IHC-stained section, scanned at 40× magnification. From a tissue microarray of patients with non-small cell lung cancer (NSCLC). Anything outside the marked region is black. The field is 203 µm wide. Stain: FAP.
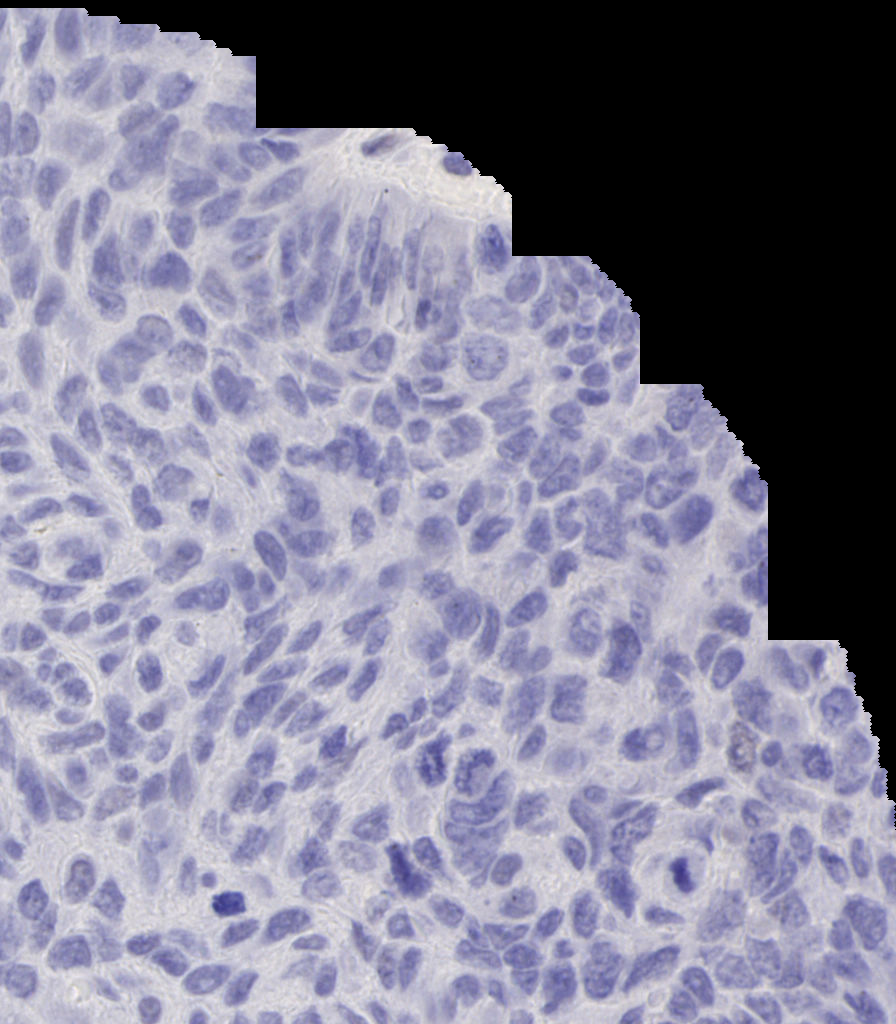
Tissue: tumor